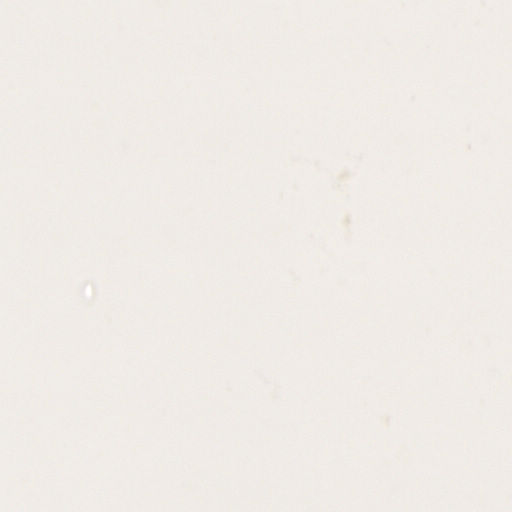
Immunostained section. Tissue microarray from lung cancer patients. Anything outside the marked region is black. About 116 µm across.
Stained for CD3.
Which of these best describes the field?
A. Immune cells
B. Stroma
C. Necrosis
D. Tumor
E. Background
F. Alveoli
E. Background